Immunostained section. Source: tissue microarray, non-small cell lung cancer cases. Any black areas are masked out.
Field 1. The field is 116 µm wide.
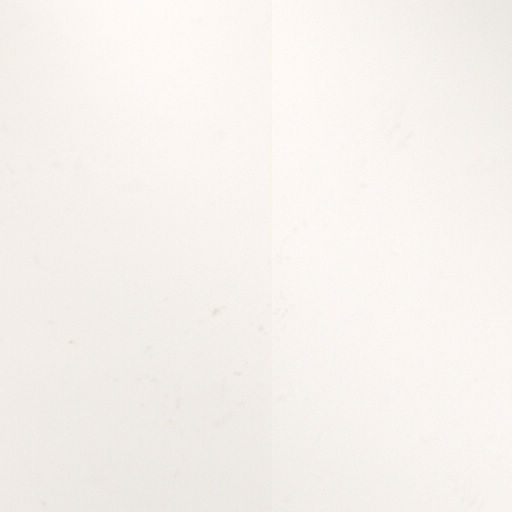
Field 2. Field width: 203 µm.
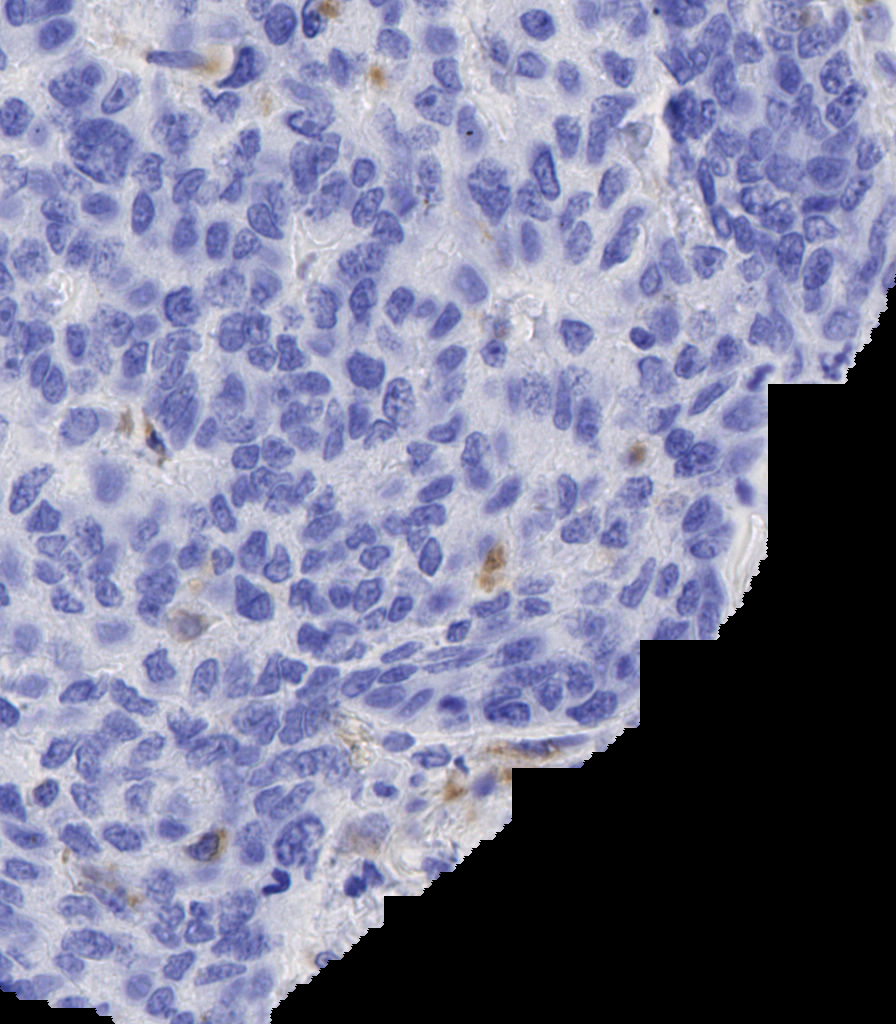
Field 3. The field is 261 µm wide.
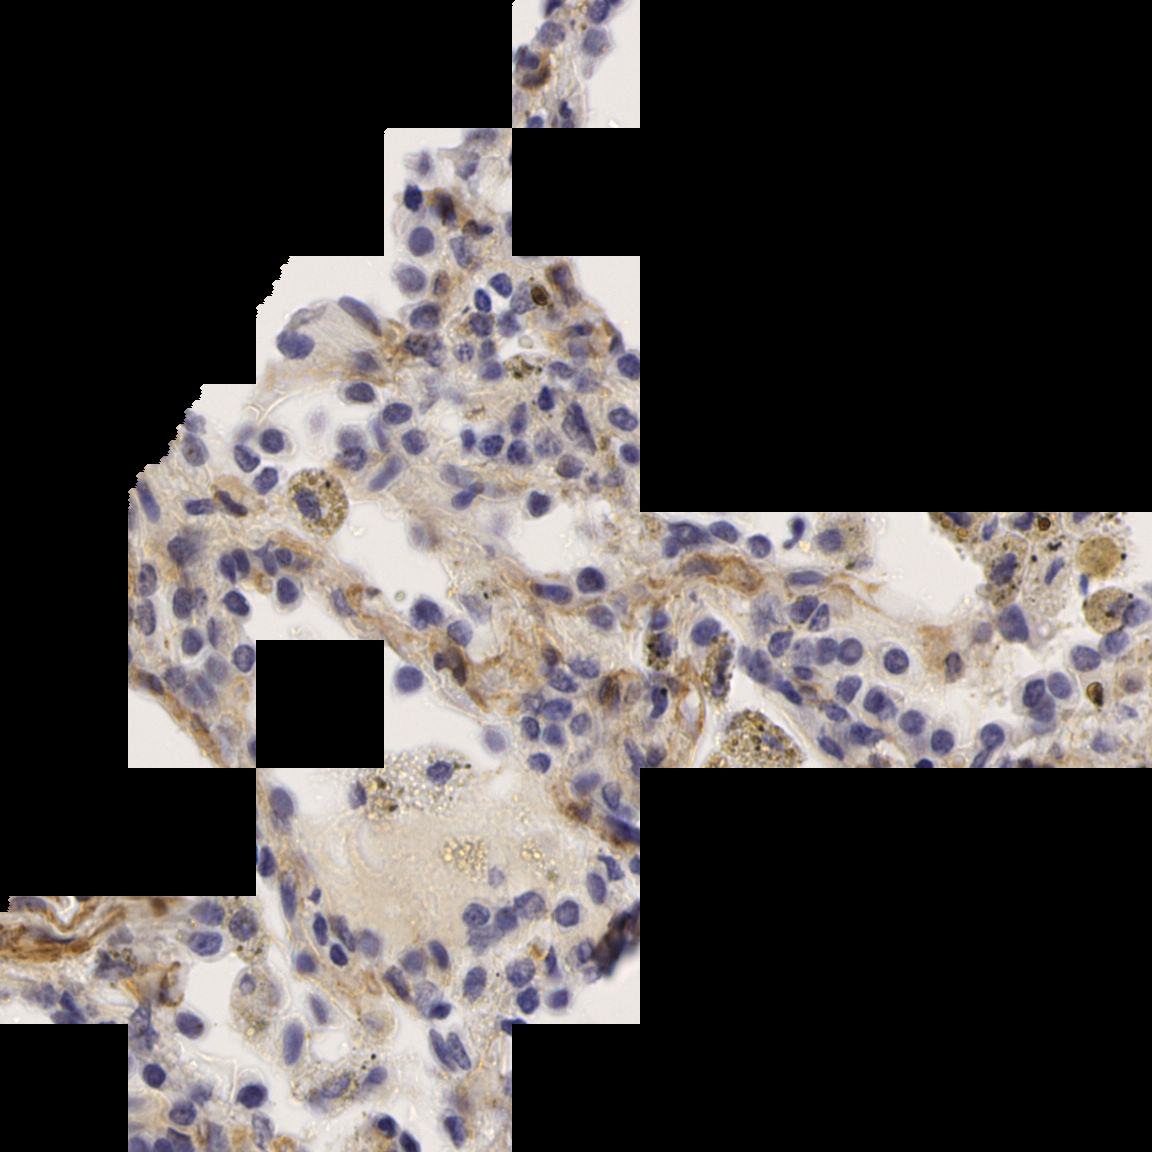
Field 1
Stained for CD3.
Background.
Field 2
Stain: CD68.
The field consists mainly of tumor.
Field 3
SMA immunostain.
The field consists mainly of alveolar tissue.